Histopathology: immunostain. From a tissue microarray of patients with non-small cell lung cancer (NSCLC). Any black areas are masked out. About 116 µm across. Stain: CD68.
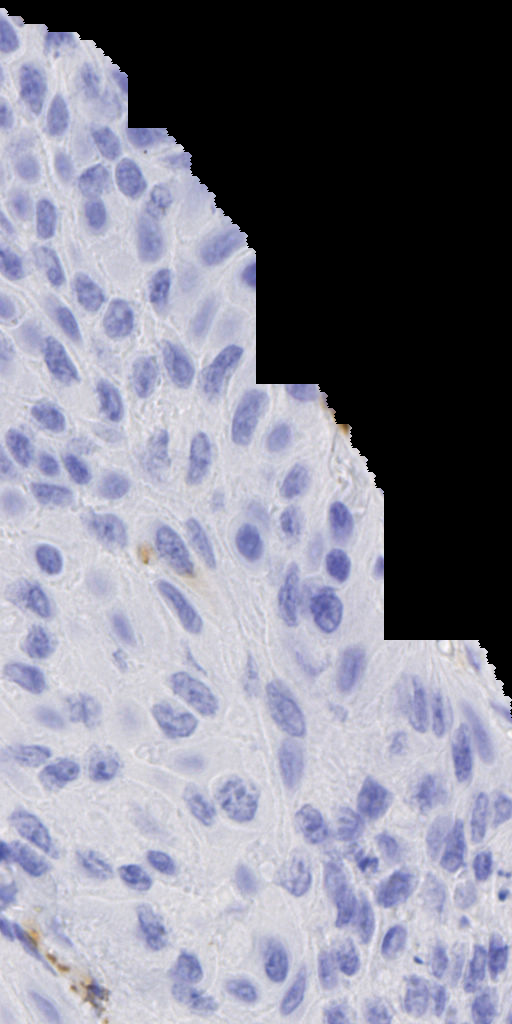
{"tissue": "tumor"}